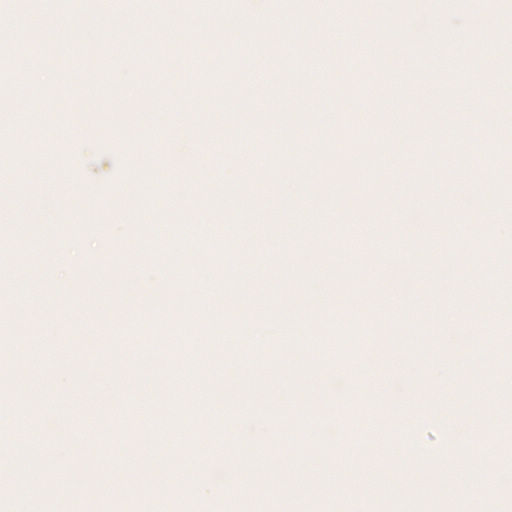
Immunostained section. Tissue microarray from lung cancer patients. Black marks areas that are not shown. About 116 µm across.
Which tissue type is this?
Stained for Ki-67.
Background.